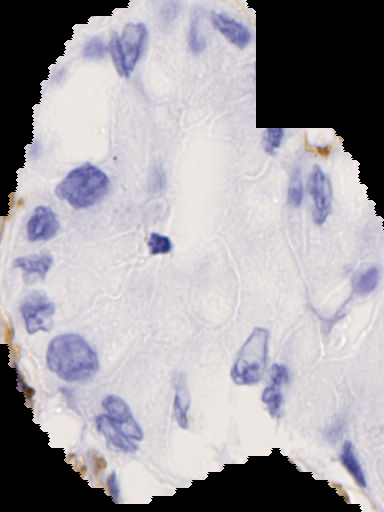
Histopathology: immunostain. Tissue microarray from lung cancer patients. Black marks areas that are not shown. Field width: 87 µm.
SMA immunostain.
{"tissue": "tumor"}